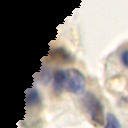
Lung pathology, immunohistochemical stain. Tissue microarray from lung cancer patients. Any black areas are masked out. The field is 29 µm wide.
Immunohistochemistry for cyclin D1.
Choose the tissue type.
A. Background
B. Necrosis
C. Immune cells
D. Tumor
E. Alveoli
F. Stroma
E. Alveoli